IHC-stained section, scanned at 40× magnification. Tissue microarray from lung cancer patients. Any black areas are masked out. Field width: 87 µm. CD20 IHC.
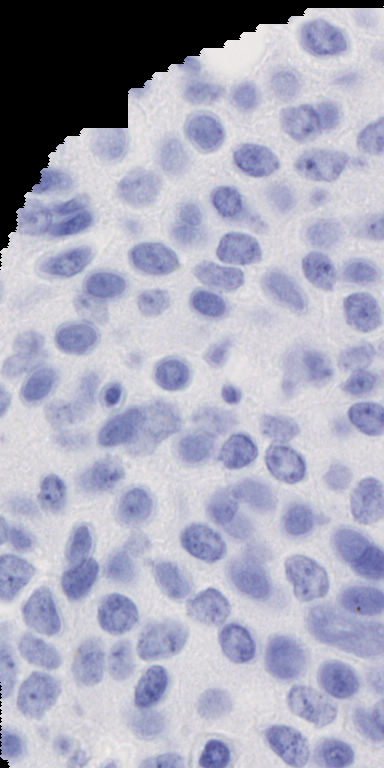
Tissue type: tumor tissue.